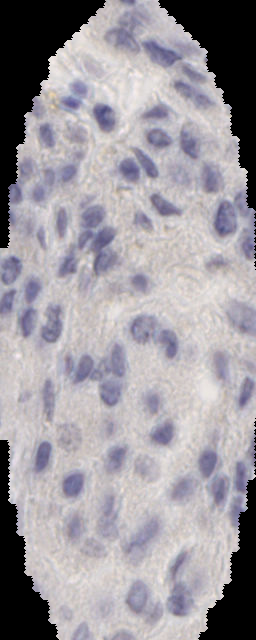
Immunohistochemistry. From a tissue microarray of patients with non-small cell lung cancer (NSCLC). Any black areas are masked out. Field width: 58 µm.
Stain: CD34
Tissue: tumor